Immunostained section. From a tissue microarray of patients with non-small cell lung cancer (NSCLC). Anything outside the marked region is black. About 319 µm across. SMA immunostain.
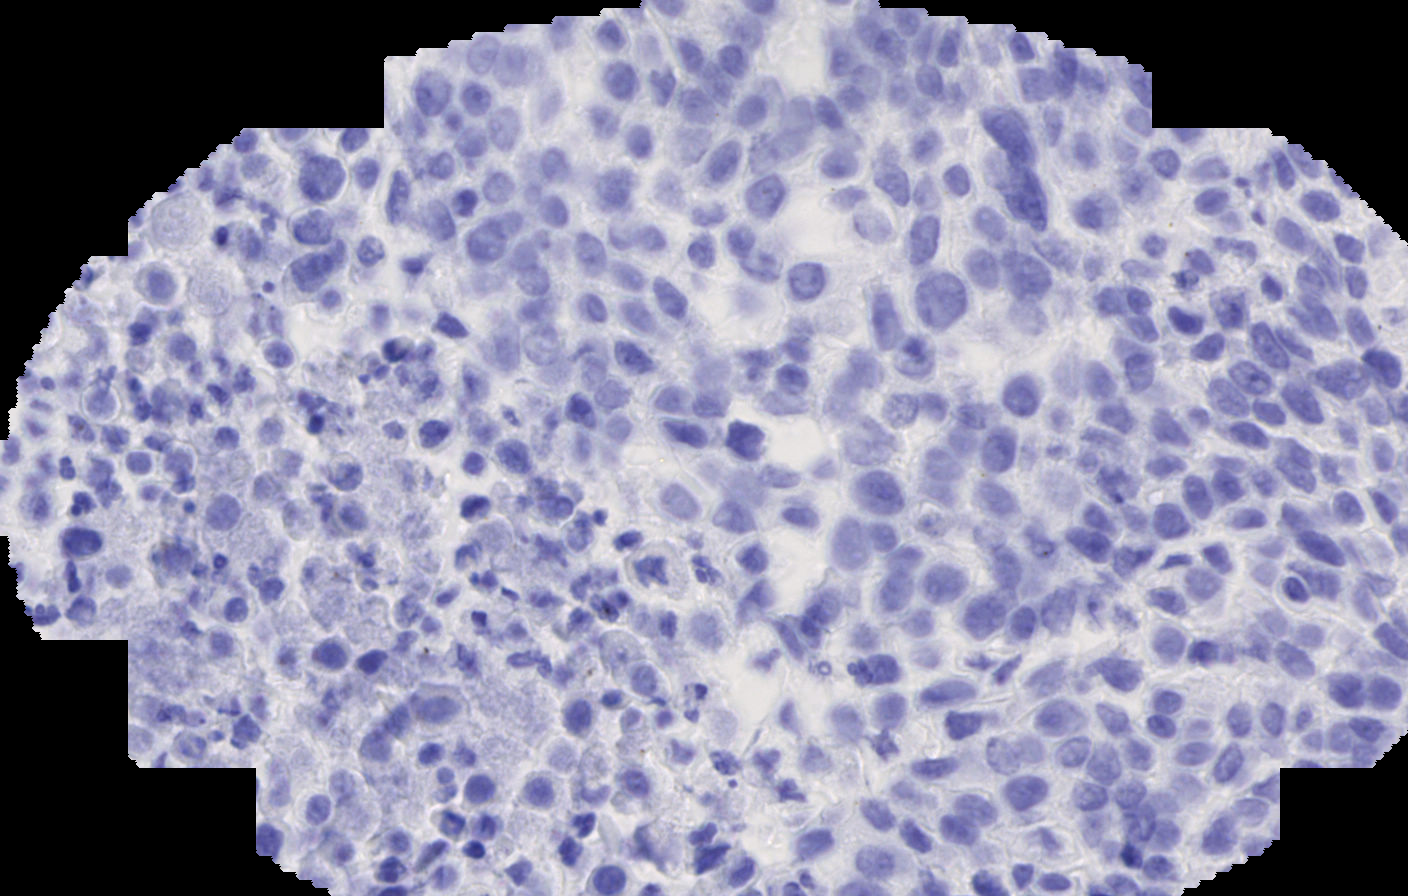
The field consists mainly of tumor.